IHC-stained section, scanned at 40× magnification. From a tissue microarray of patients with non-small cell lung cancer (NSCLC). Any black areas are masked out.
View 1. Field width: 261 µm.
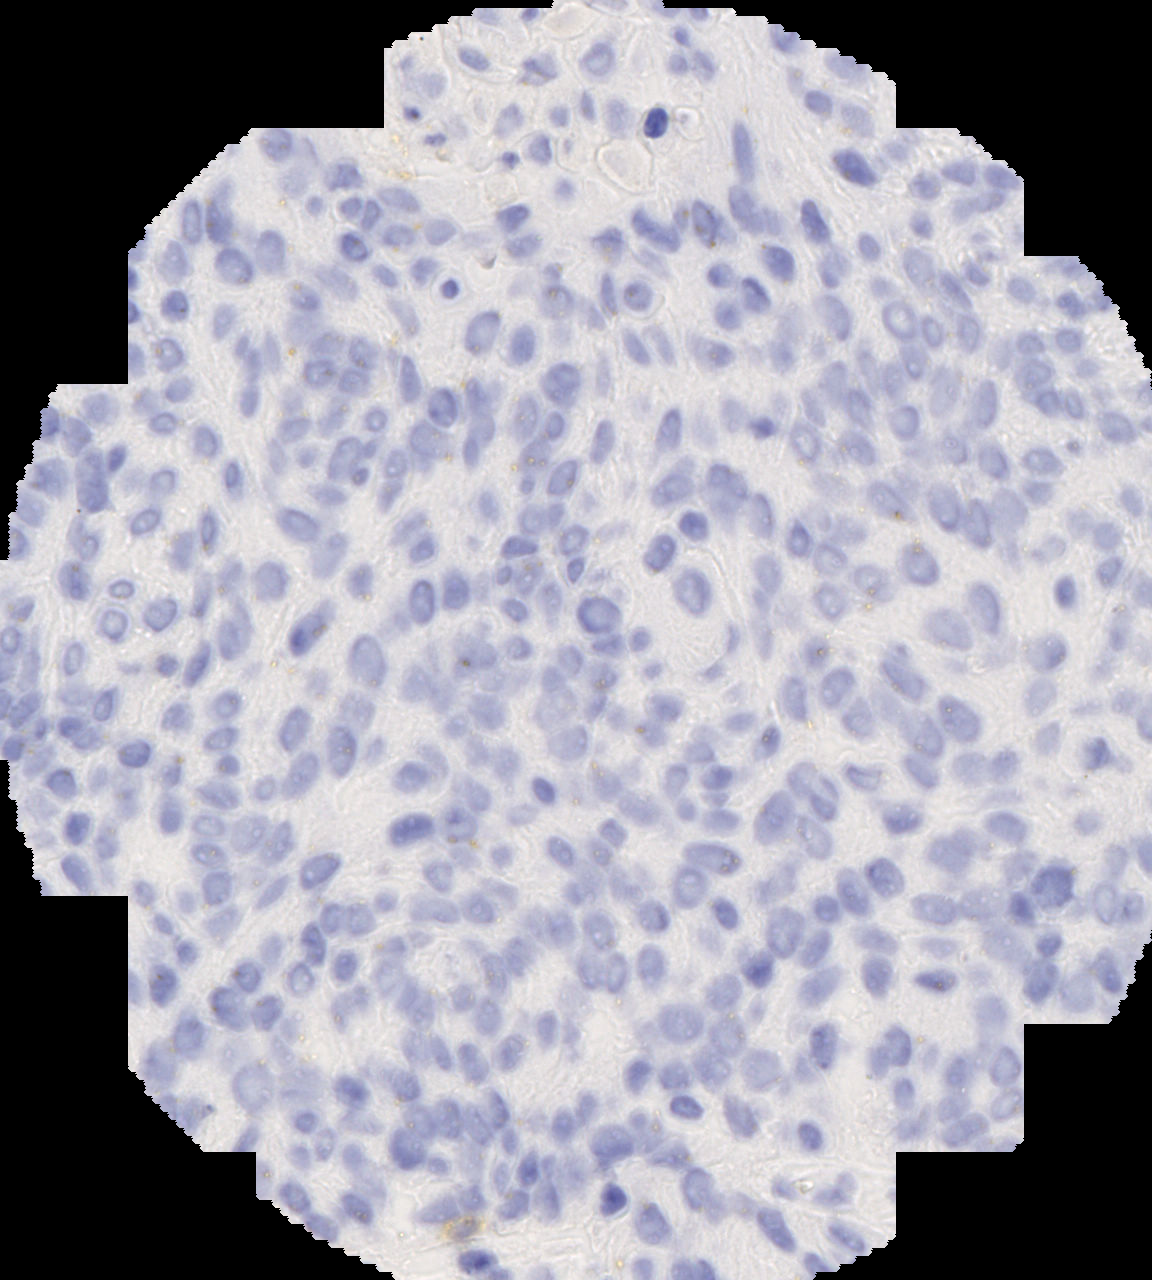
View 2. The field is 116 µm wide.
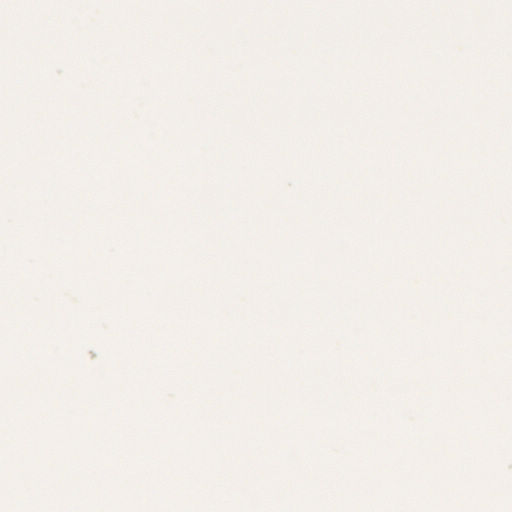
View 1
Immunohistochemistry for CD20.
This field shows tumor tissue.
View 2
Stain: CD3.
Labeled "background".